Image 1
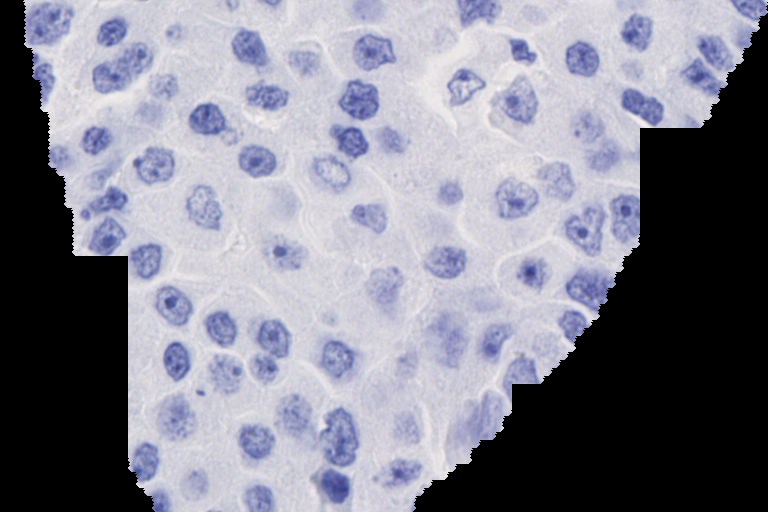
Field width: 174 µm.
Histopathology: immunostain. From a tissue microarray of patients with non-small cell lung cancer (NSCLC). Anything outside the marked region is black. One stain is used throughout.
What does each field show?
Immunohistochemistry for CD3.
Tumor tissue.
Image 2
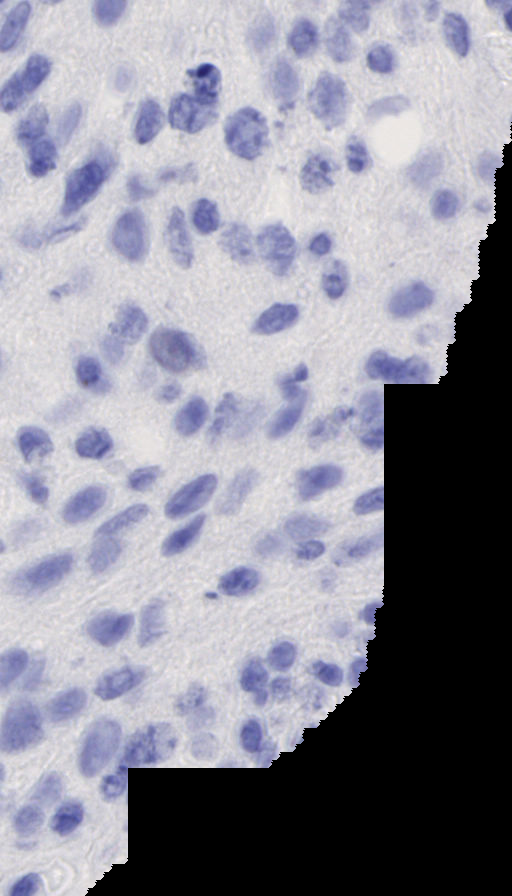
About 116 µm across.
Tumor tissue.